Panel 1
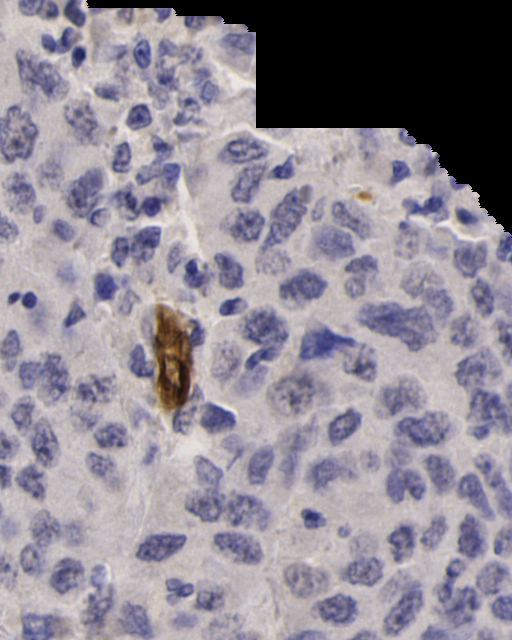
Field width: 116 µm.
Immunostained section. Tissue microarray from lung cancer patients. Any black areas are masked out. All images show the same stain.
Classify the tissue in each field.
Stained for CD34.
Tumor tissue.
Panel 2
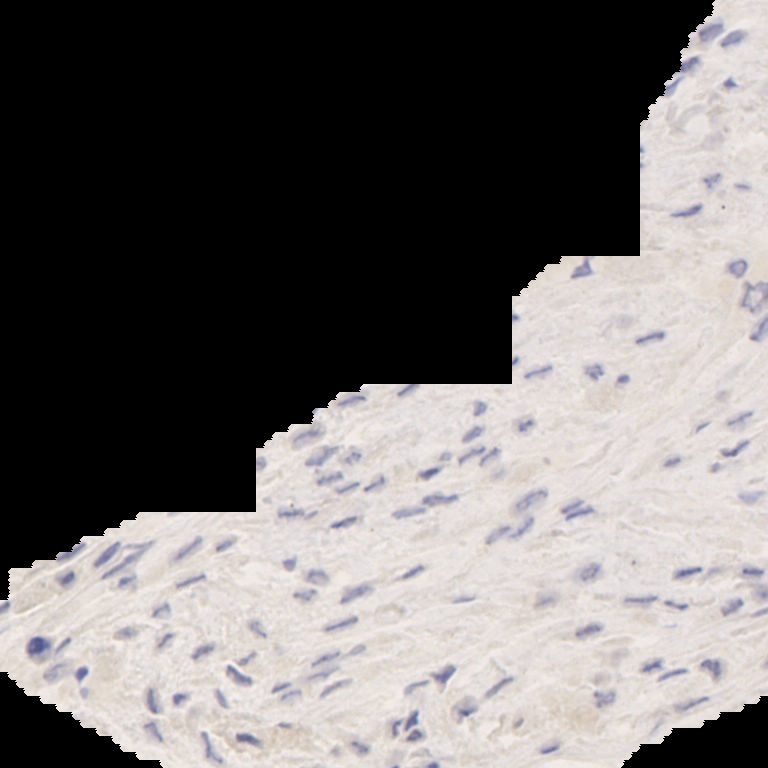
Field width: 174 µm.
Stromal tissue.
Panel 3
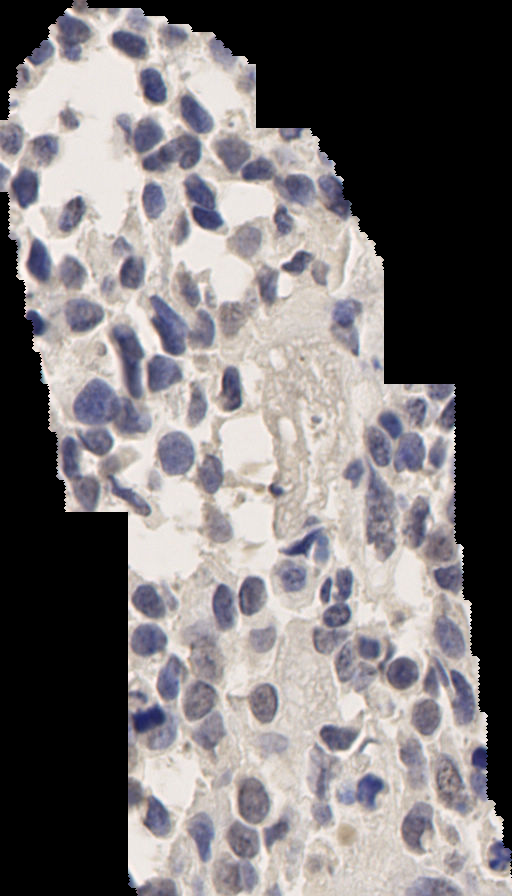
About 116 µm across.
Tumor tissue.
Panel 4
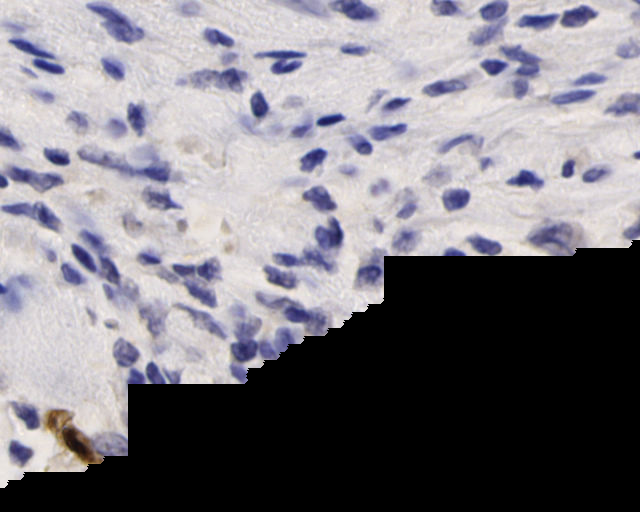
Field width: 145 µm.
Stromal tissue.
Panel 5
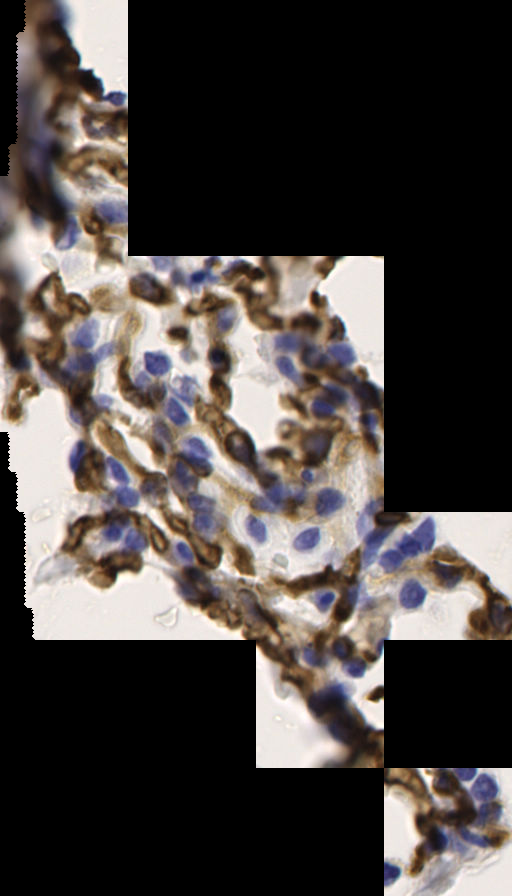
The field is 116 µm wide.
Alveoli.
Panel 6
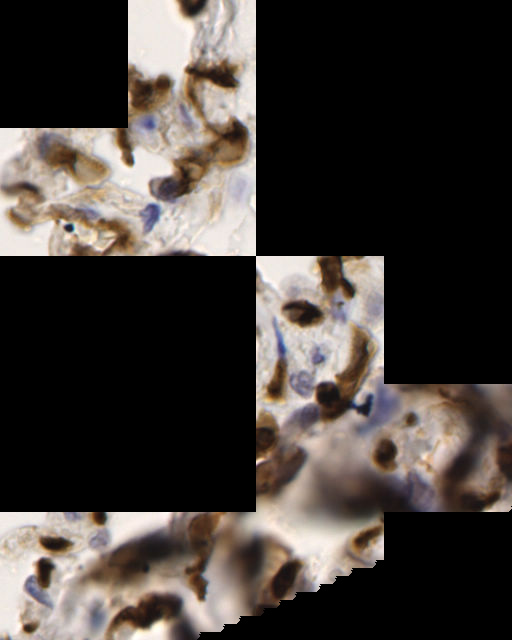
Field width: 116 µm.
Alveoli.